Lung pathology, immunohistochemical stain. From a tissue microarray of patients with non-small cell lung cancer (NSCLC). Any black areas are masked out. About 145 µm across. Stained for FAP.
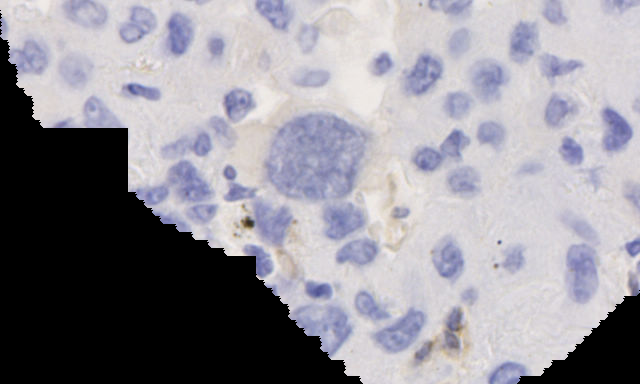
This field shows tumor cells.